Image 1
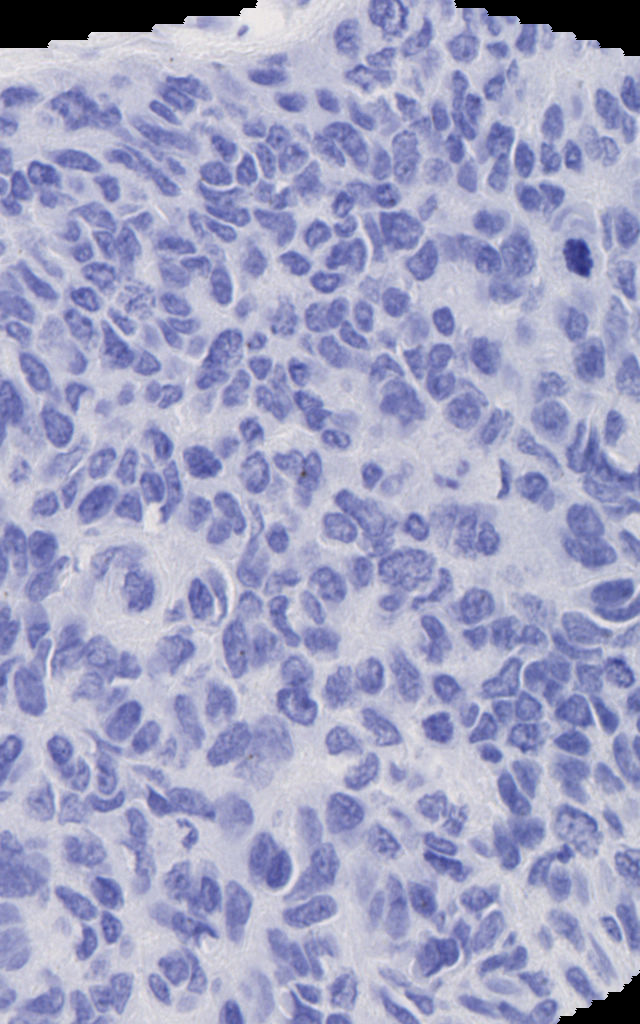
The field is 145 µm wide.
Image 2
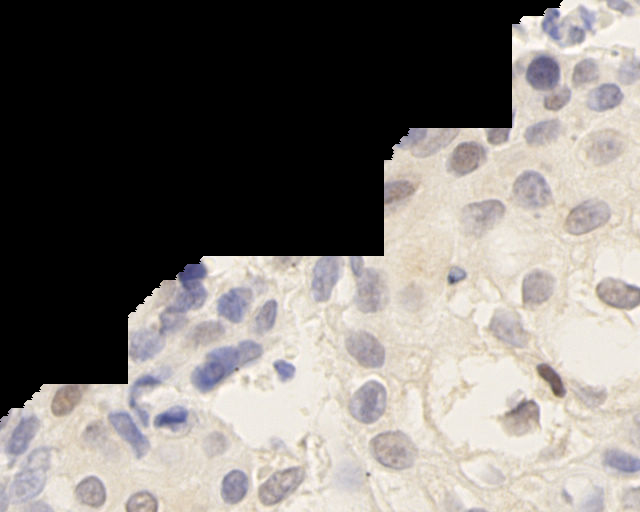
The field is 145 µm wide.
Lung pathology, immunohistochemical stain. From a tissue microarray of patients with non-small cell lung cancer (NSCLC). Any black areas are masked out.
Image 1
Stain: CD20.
{"tissue": "tumor"}
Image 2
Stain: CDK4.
{"tissue": "tumor"}